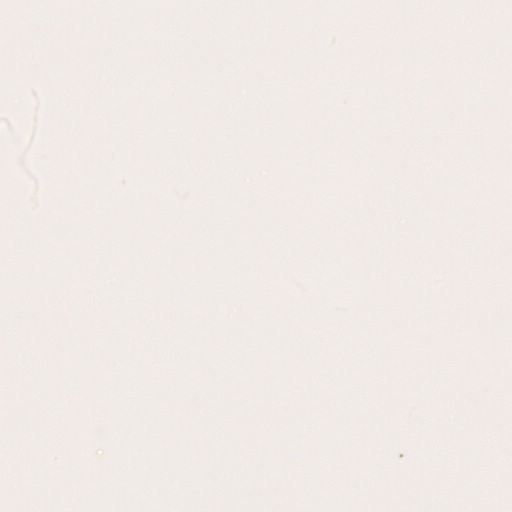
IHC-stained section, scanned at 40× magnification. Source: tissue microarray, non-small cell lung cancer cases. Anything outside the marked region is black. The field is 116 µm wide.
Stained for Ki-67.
Labeled "background".